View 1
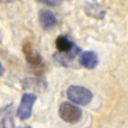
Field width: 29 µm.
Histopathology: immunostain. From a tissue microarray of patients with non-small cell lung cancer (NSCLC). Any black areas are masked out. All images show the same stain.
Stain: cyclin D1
Tissue: alveoli
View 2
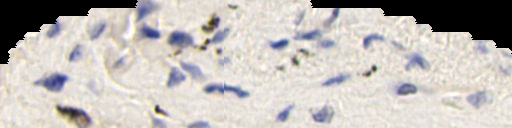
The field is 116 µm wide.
Tissue: stroma
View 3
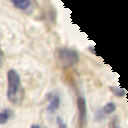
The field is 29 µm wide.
Tissue: alveoli
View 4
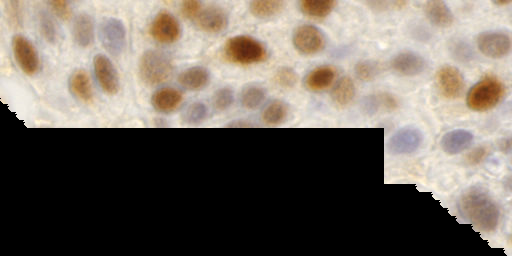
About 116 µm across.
Tissue: tumor